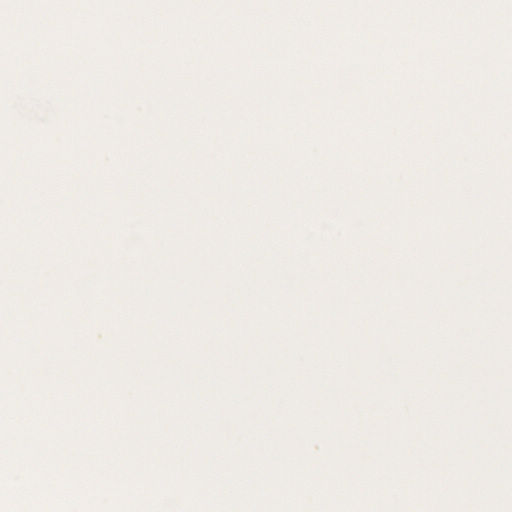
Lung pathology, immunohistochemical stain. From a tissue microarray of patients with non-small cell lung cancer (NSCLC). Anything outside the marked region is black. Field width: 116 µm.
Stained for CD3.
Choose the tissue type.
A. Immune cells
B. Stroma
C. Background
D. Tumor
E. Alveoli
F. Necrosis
C. Background